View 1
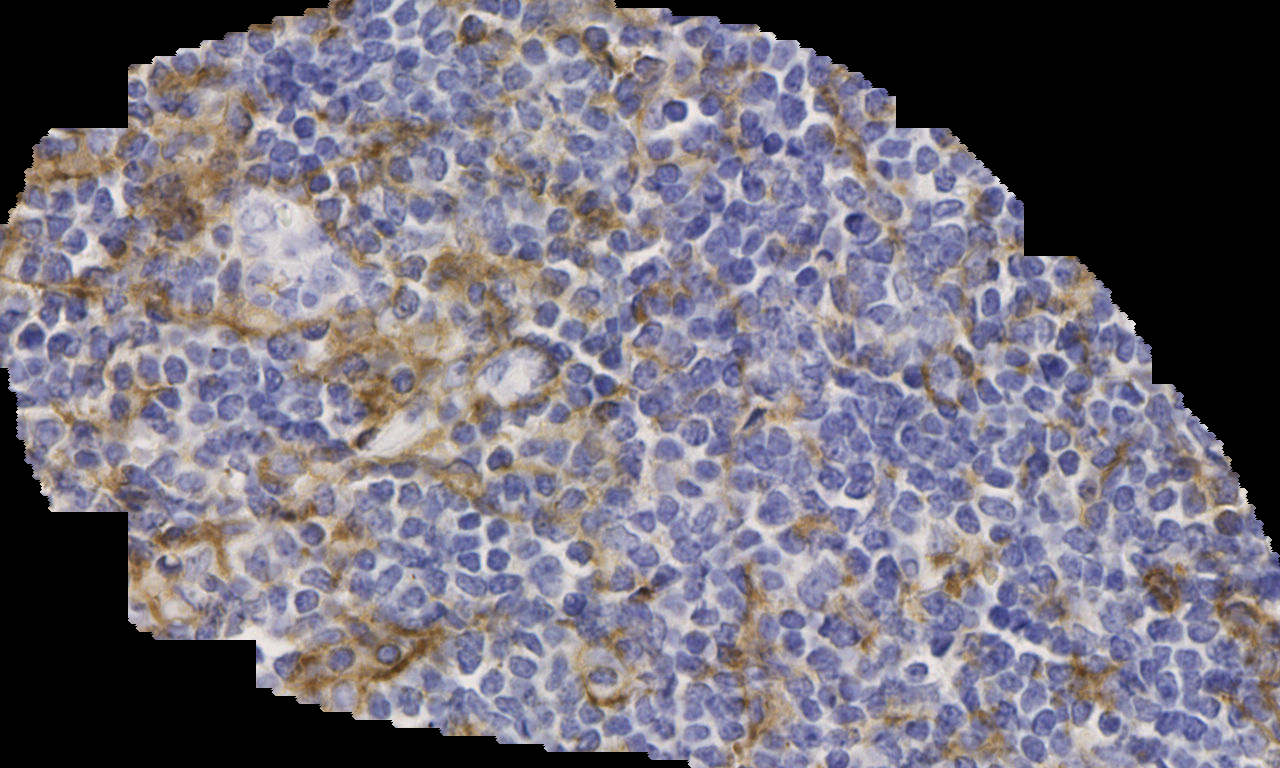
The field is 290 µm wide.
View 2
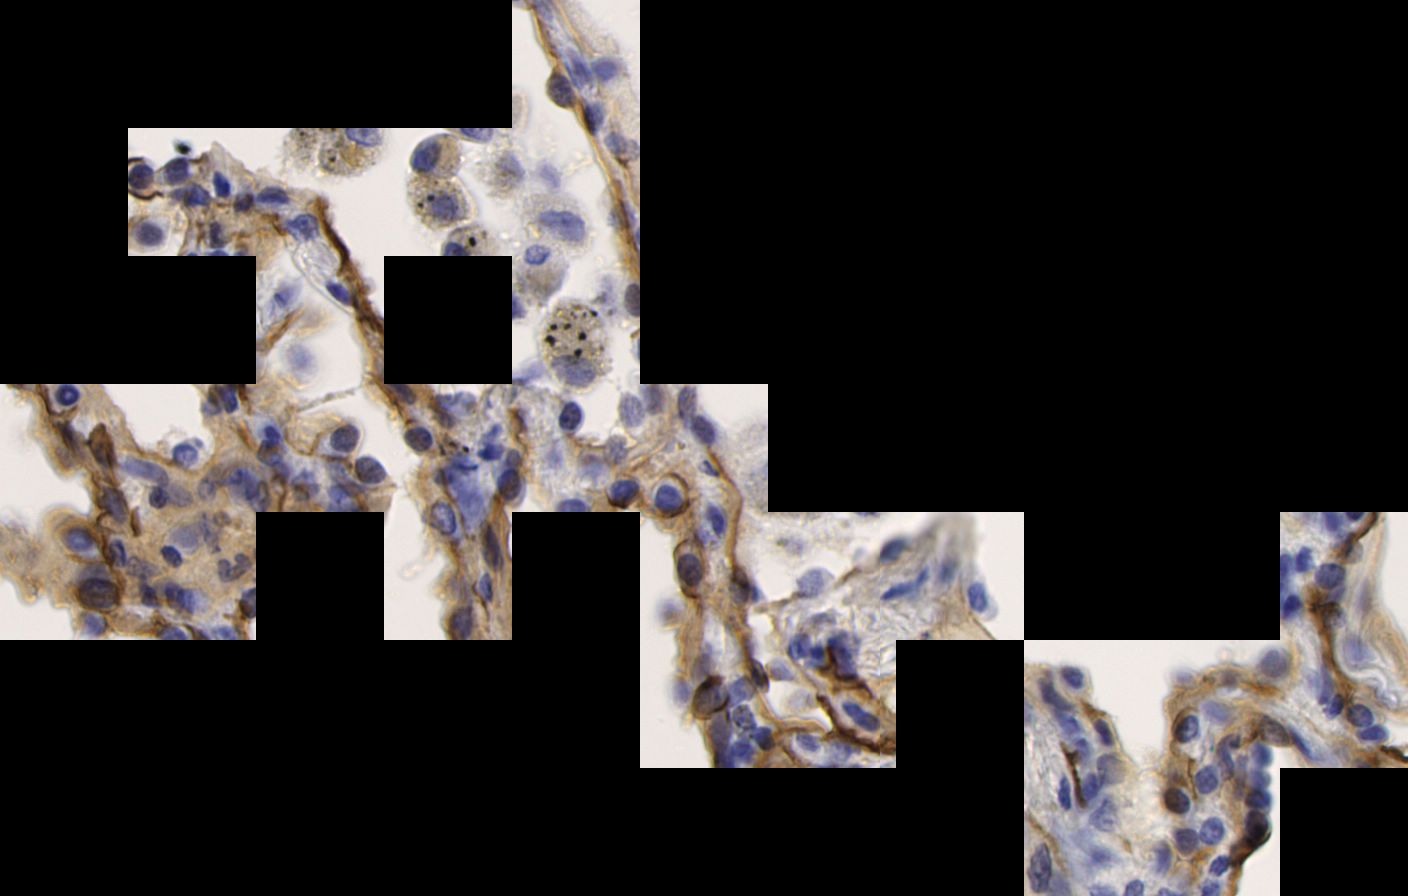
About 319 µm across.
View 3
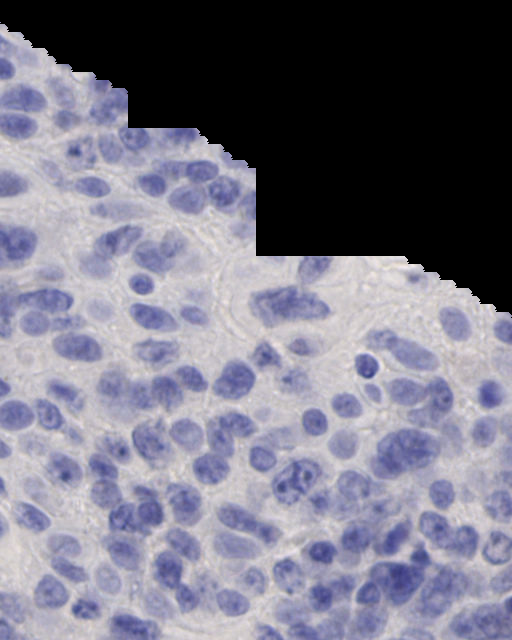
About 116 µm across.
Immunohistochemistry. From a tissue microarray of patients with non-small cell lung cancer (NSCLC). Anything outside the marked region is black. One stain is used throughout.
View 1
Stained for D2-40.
The region was marked as immune cells.
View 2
The field consists mainly of alveoli.
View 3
The region was marked as tumor cells.